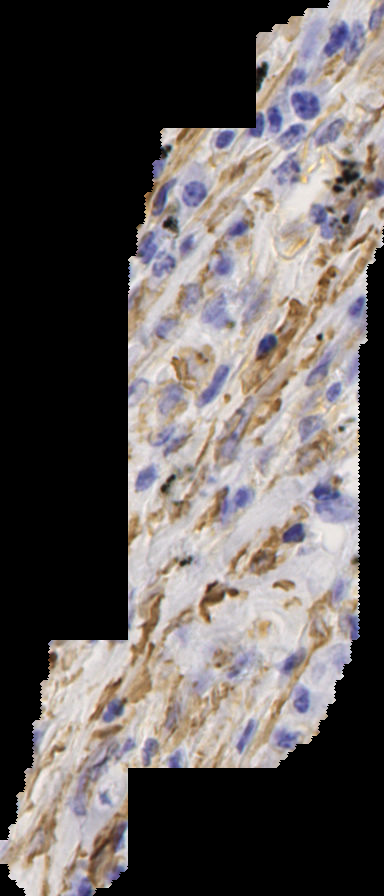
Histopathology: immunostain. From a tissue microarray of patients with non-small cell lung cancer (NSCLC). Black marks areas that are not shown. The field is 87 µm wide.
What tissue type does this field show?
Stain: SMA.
Stromal tissue.